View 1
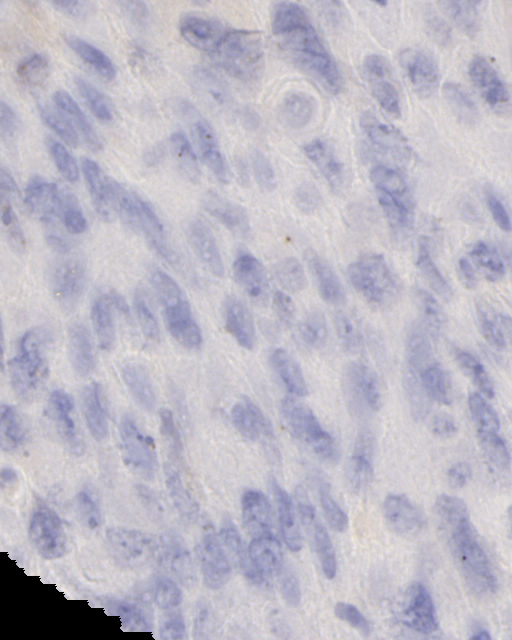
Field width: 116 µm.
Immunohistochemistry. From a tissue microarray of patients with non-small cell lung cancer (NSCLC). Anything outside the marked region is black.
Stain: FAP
Tissue: stroma
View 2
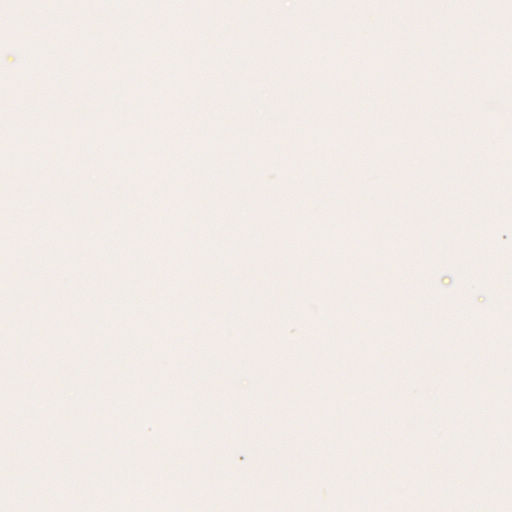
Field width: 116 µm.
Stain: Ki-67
Tissue: background